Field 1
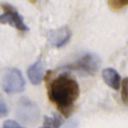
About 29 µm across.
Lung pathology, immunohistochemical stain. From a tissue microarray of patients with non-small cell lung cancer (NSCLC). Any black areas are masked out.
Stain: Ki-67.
The field consists mainly of alveoli.
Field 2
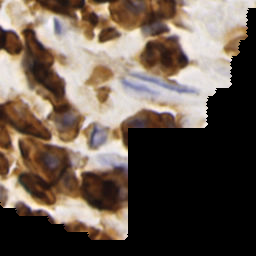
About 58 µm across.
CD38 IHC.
Tissue type: immune cells.
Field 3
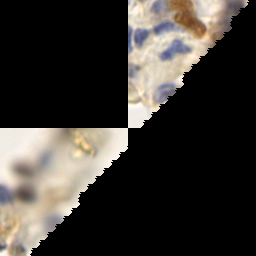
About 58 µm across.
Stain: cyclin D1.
Tissue type: alveoli.